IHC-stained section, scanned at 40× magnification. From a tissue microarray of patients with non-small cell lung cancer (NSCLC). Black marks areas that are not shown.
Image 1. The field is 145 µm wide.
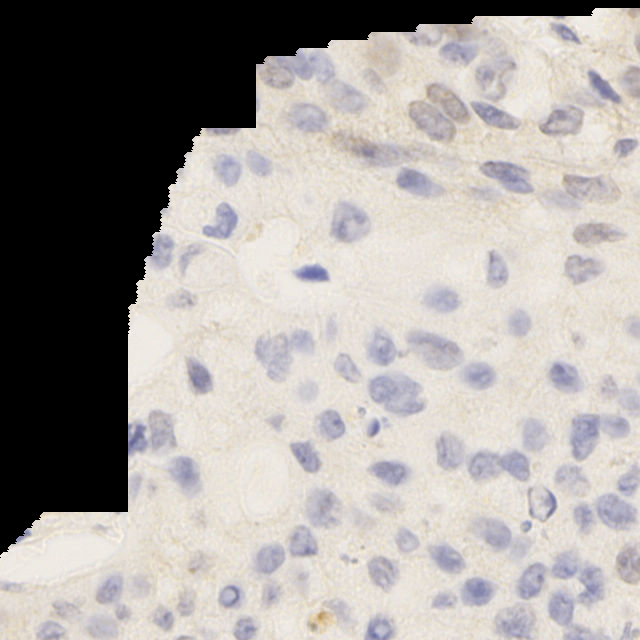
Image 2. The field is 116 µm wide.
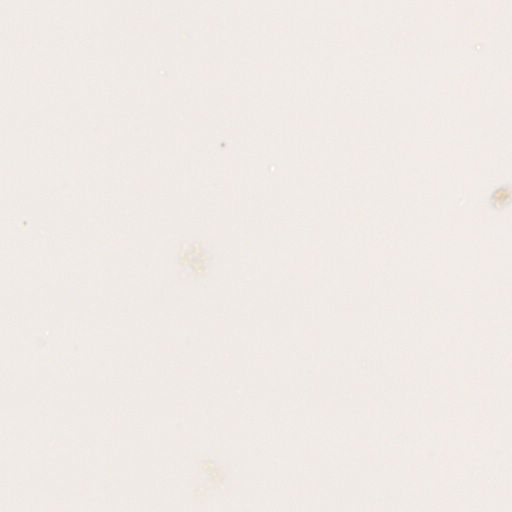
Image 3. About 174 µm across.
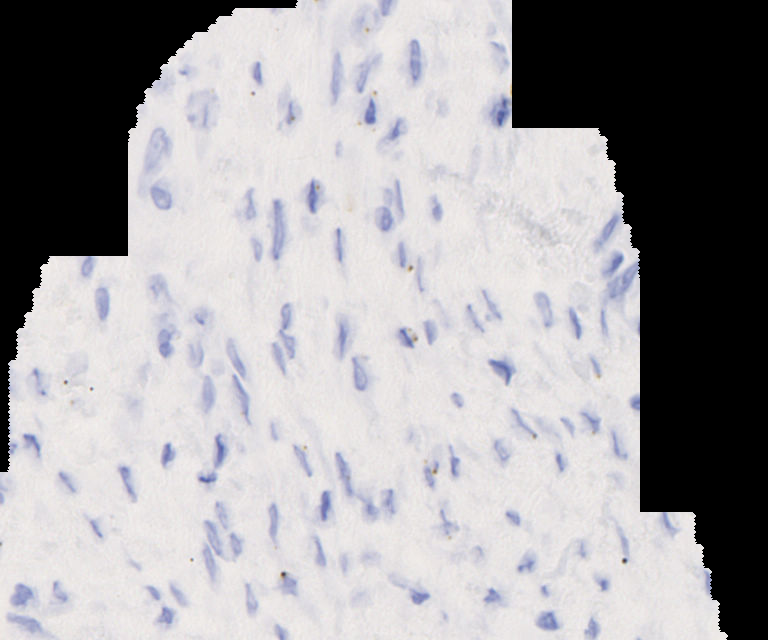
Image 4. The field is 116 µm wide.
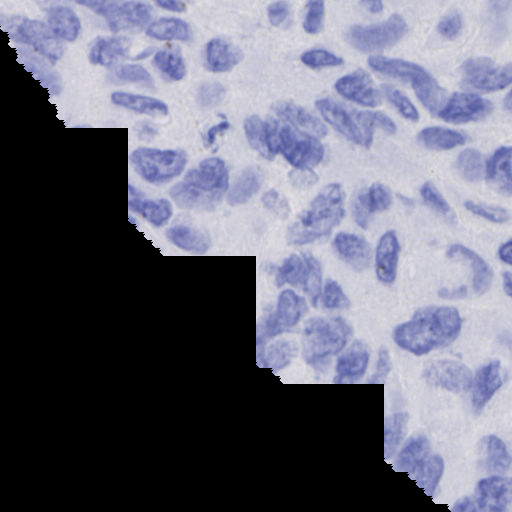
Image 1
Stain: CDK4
Tissue: tumor
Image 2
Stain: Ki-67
Tissue: background
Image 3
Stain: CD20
Tissue: stroma
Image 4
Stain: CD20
Tissue: tumor